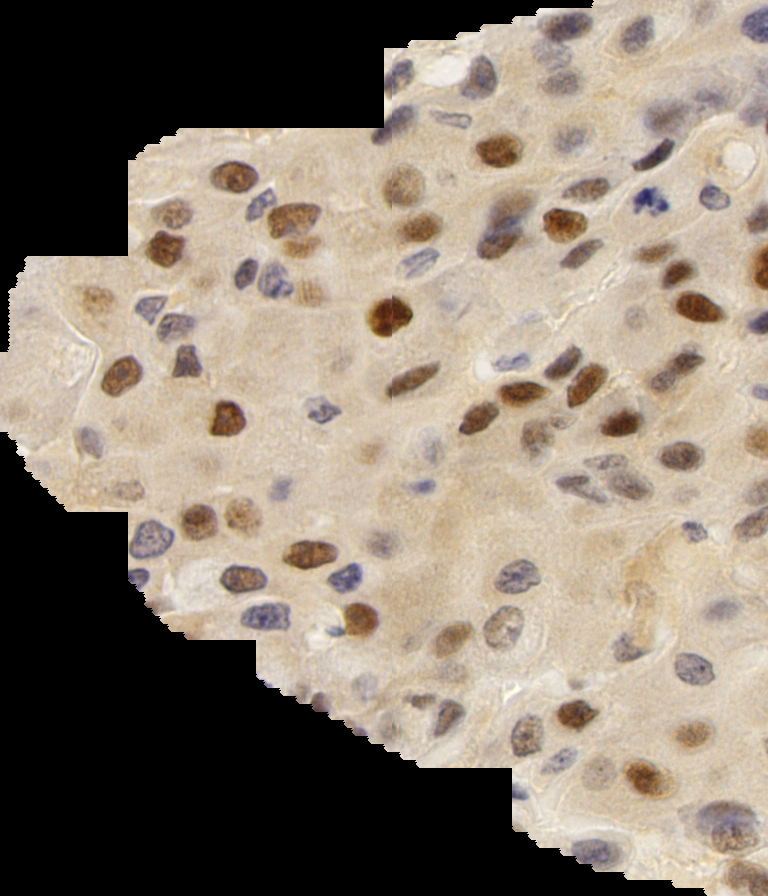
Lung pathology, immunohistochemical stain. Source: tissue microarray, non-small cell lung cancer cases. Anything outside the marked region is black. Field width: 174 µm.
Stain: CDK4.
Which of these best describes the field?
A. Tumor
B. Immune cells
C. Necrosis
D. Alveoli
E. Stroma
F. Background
A. Tumor